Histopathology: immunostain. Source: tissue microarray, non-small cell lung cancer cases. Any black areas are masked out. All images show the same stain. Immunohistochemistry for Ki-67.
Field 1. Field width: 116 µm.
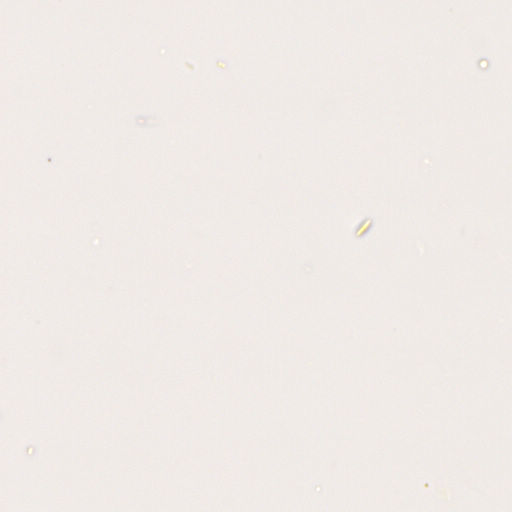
{"tissue": "background"}
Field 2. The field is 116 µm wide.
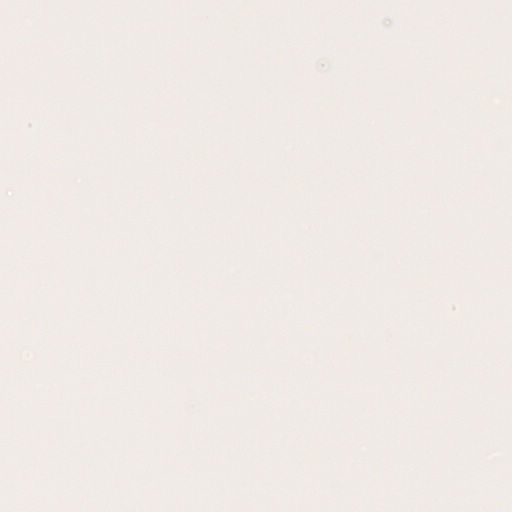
{"tissue": "background"}
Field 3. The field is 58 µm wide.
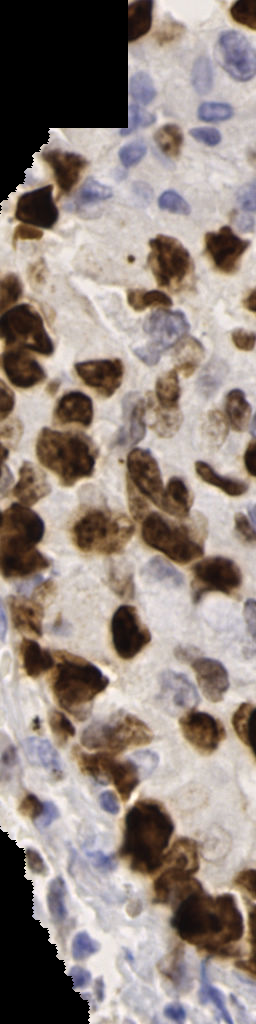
{"tissue": "tumor"}
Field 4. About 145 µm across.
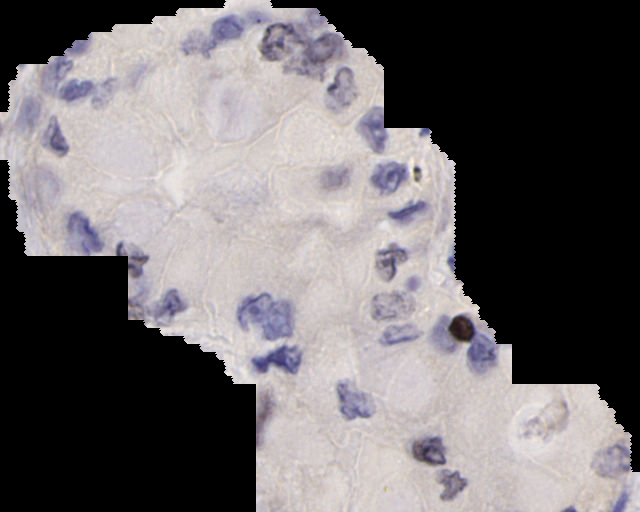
{"tissue": "tumor"}